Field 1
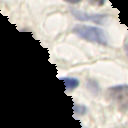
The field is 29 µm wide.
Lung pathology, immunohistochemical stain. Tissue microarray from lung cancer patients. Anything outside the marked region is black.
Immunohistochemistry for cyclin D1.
{"tissue": "alveoli"}
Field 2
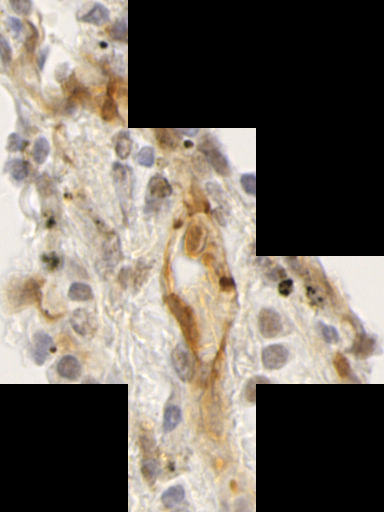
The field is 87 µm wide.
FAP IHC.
{"tissue": "alveoli"}
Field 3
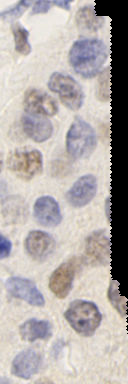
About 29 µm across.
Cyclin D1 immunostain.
{"tissue": "tumor"}
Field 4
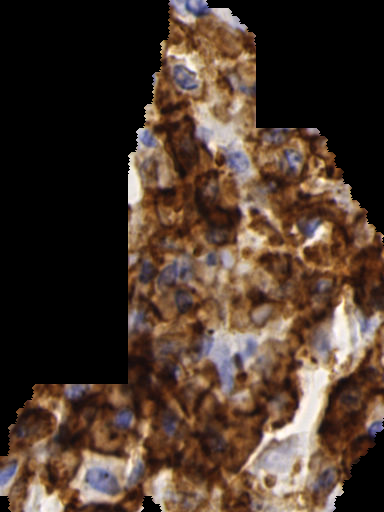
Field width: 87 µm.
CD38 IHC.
{"tissue": "immune cells"}